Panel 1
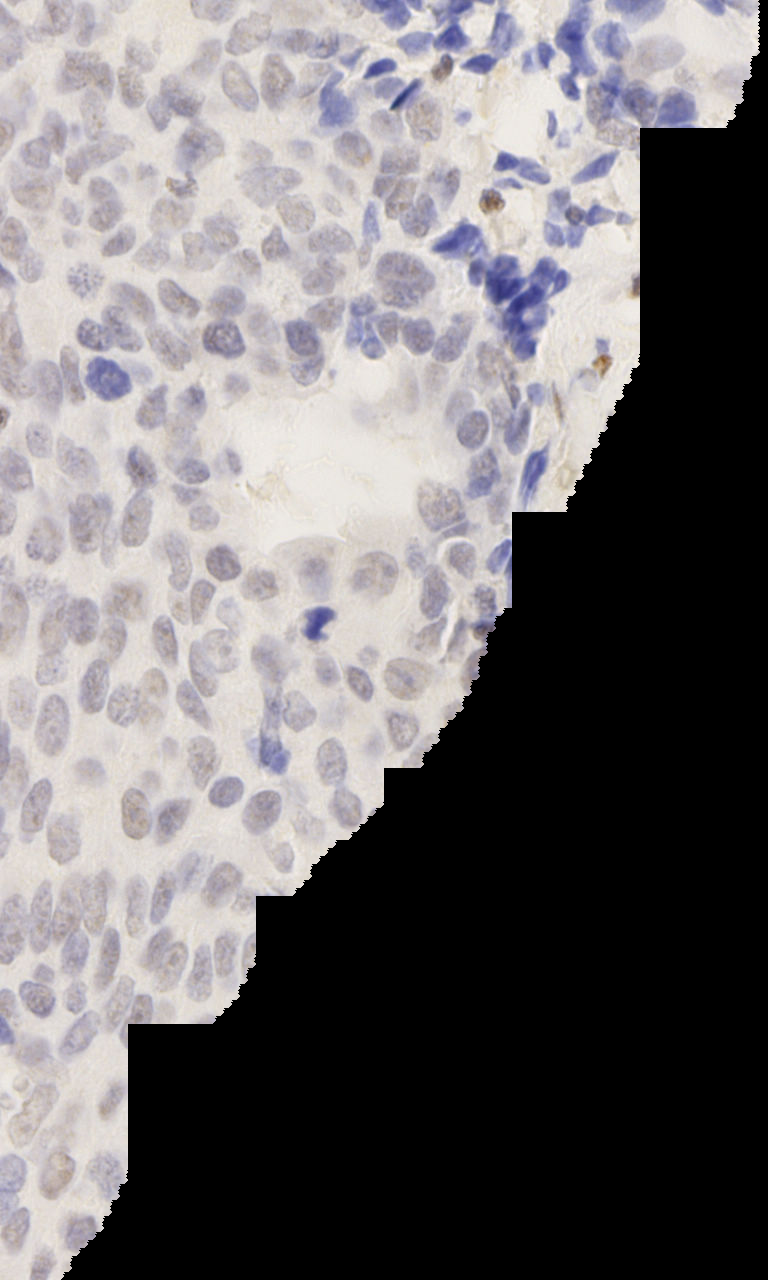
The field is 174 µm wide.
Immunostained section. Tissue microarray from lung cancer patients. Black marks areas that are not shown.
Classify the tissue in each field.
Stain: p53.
Tumor.
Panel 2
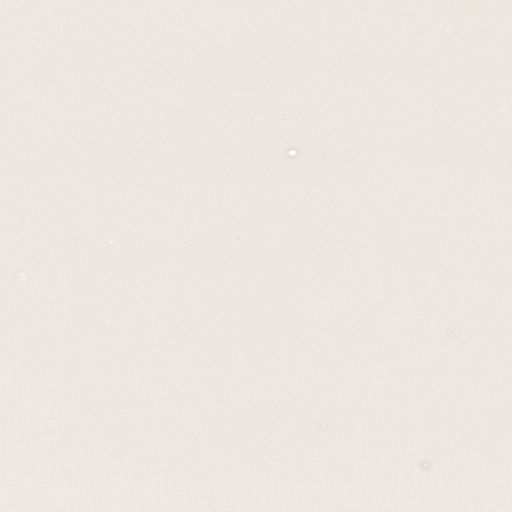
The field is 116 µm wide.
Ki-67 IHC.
Background.